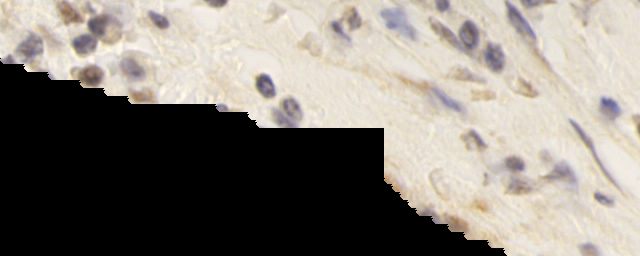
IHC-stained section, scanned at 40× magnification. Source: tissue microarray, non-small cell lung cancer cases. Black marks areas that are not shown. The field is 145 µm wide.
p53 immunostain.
Tissue type: stromal tissue.